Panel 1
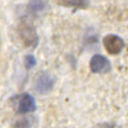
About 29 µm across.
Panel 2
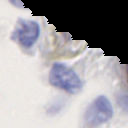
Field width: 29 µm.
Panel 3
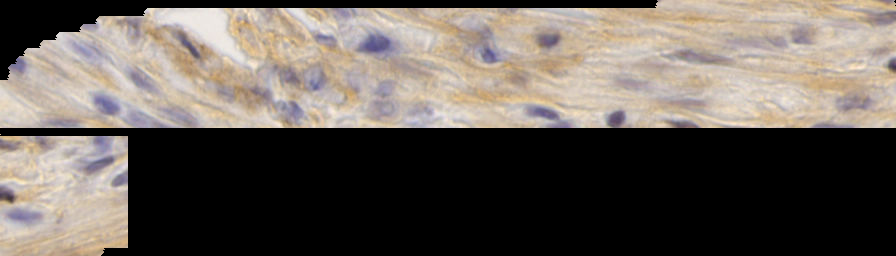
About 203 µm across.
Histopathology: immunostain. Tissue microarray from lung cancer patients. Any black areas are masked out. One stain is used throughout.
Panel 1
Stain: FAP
Tissue: alveoli
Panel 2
Tissue: alveoli
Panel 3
Tissue: stroma